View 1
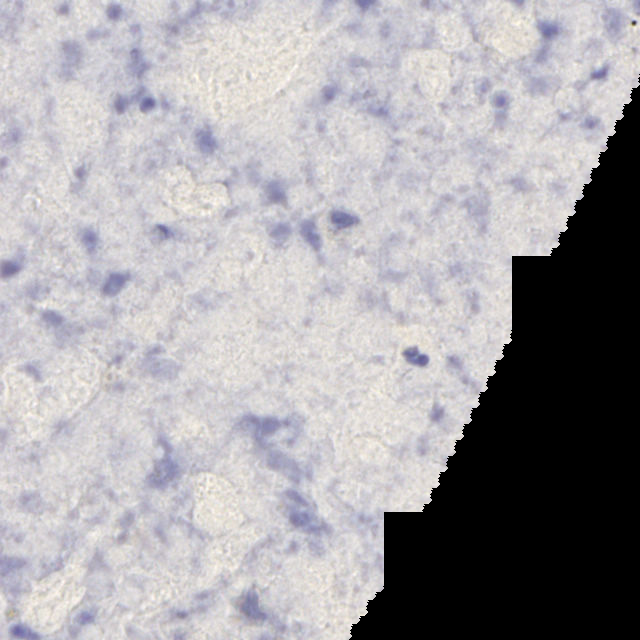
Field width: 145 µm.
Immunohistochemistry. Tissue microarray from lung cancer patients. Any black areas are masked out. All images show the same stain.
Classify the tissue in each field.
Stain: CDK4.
Necrosis.
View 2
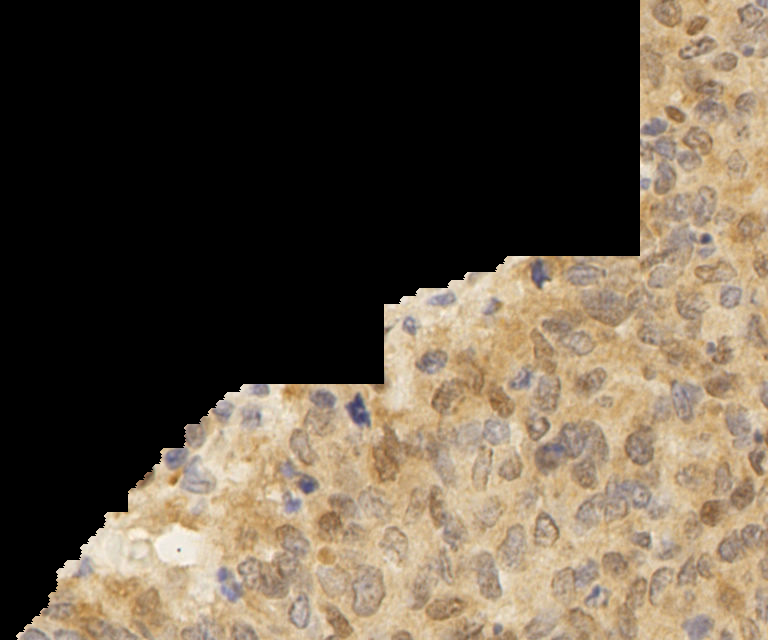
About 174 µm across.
Tumor cells.
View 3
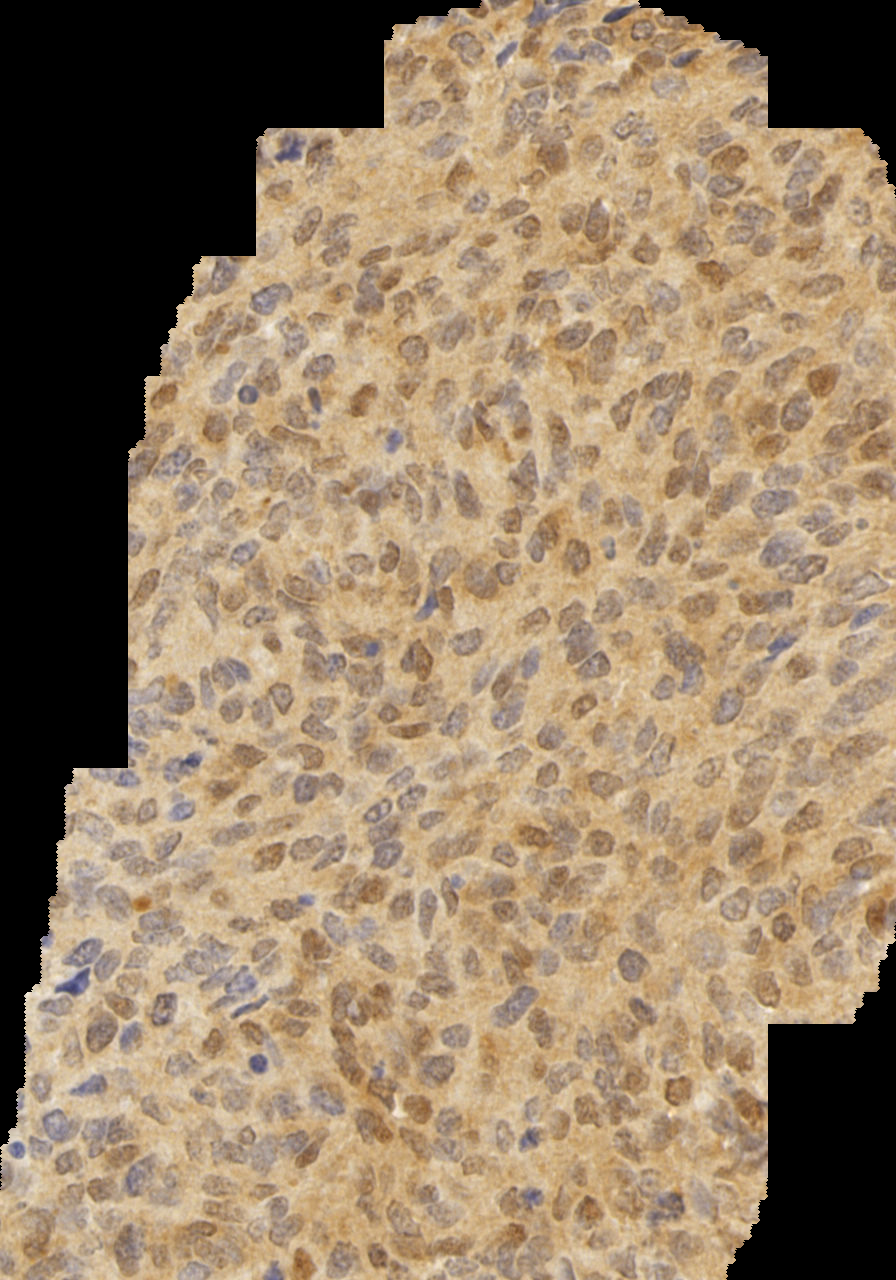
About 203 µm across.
Tumor cells.